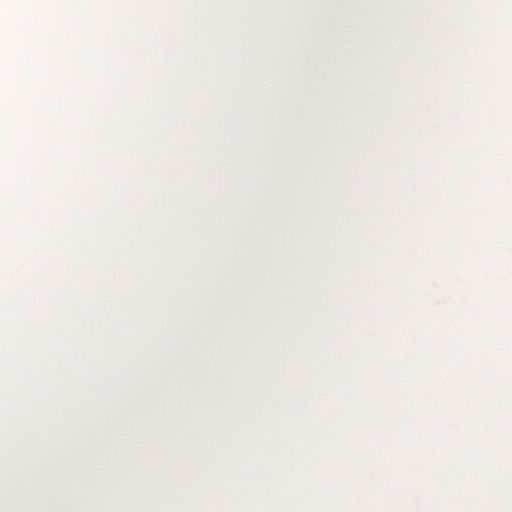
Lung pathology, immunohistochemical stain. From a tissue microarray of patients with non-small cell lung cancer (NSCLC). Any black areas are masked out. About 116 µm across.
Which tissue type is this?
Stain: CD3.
Background.